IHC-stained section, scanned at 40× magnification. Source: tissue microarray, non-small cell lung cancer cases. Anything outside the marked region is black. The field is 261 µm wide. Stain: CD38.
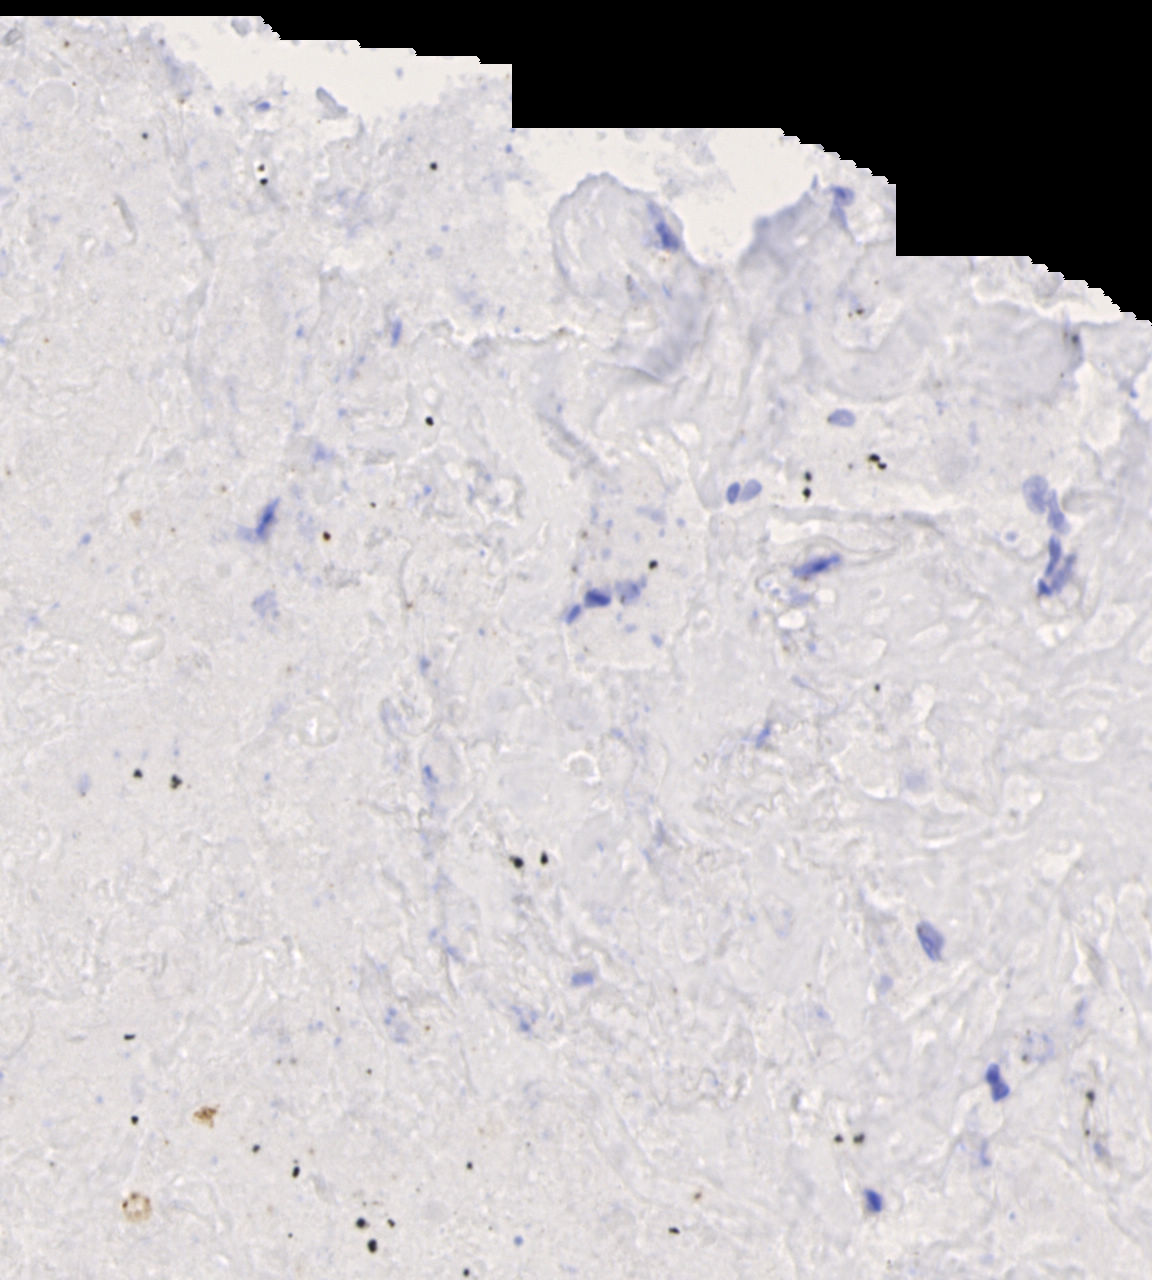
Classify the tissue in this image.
Necrotic tissue.